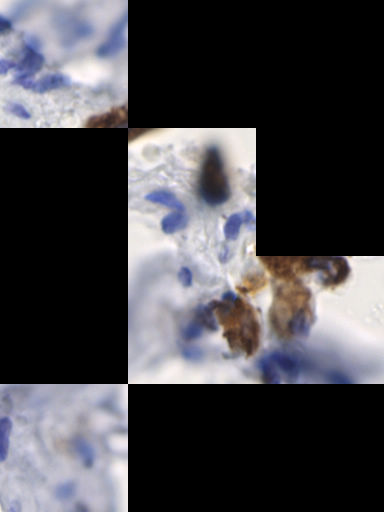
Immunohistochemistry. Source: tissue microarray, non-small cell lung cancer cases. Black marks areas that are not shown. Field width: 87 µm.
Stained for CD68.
Predominantly alveolar tissue.